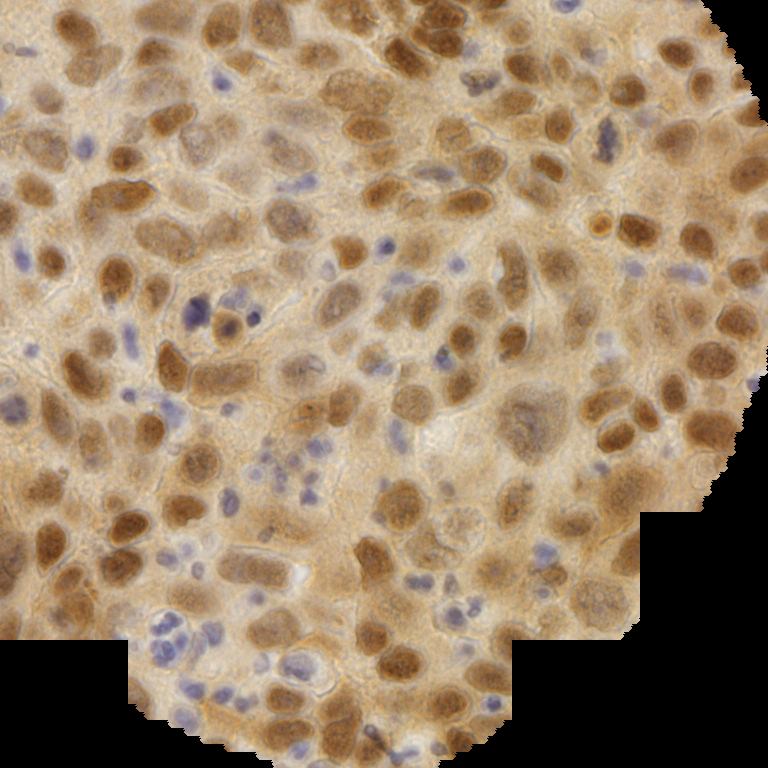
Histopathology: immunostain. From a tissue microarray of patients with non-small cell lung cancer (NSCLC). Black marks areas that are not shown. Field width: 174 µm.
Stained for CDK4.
Tissue type: tumor tissue.